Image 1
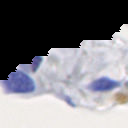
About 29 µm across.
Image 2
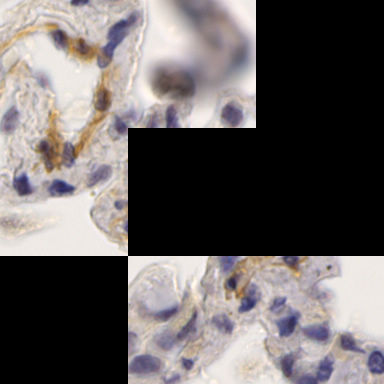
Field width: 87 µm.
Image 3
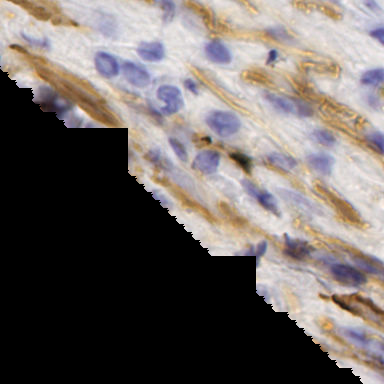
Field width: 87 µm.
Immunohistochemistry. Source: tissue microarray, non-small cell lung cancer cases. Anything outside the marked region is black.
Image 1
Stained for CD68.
The region was marked as alveolar tissue.
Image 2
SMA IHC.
This field shows alveolar tissue.
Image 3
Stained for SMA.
The field consists mainly of stromal tissue.